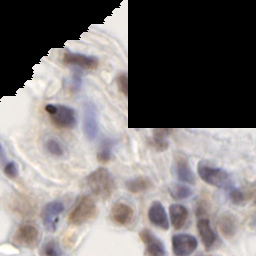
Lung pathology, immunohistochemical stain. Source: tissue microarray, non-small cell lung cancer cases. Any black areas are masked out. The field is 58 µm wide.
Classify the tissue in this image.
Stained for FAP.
Alveoli.